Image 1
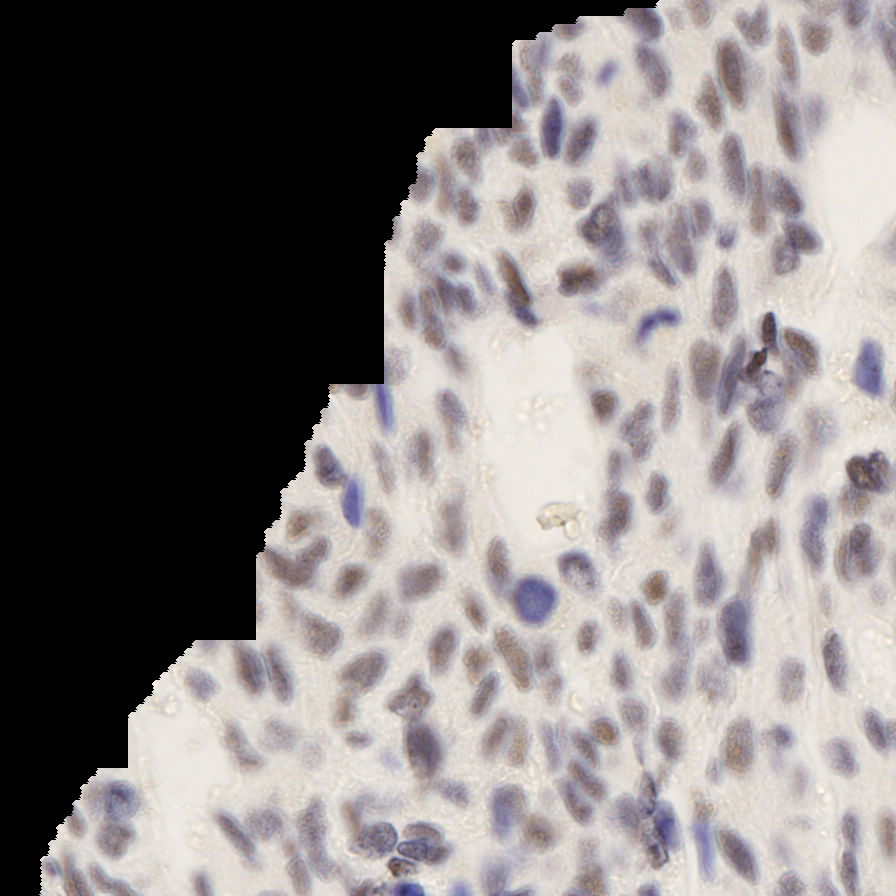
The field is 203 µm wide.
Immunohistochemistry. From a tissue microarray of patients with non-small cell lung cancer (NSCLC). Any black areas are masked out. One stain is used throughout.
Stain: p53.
The region was marked as tumor.
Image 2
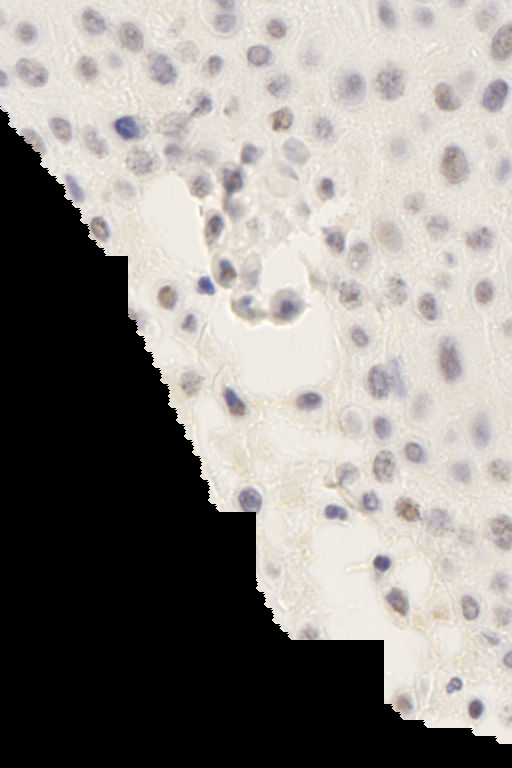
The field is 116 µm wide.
Tumor.
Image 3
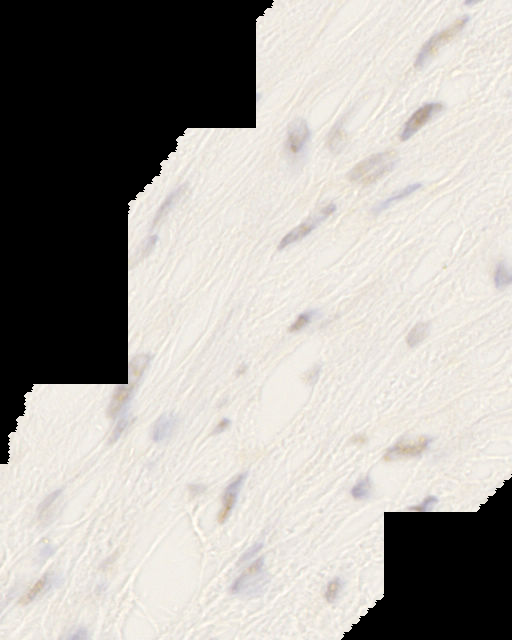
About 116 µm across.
Tissue type: stromal tissue.
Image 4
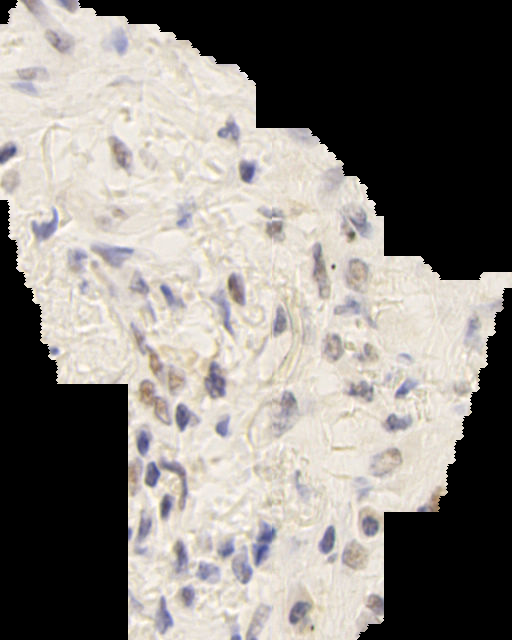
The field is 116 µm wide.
The region was marked as stromal tissue.